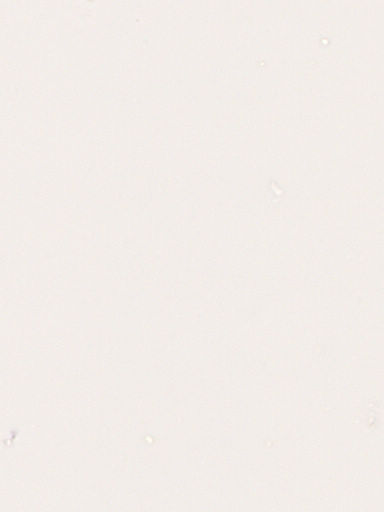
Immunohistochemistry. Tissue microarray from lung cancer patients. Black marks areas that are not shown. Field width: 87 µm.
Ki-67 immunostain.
Labeled "background".